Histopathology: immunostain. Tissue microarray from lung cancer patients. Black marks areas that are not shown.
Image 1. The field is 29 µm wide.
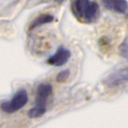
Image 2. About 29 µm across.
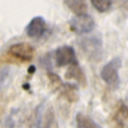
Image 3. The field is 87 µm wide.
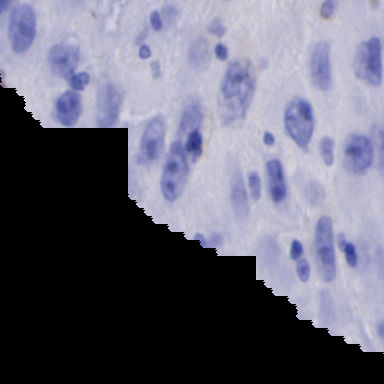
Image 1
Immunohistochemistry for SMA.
Predominantly alveolar tissue.
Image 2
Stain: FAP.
Alveolar tissue.
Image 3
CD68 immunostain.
This field shows tumor tissue.